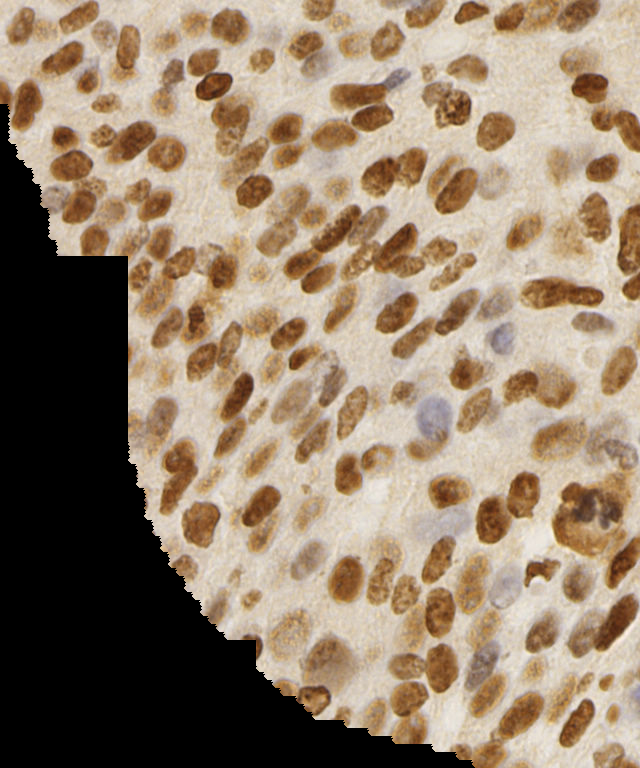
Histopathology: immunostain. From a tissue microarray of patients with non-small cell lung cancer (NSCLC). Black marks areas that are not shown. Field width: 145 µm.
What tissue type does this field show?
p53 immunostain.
Tumor cells.